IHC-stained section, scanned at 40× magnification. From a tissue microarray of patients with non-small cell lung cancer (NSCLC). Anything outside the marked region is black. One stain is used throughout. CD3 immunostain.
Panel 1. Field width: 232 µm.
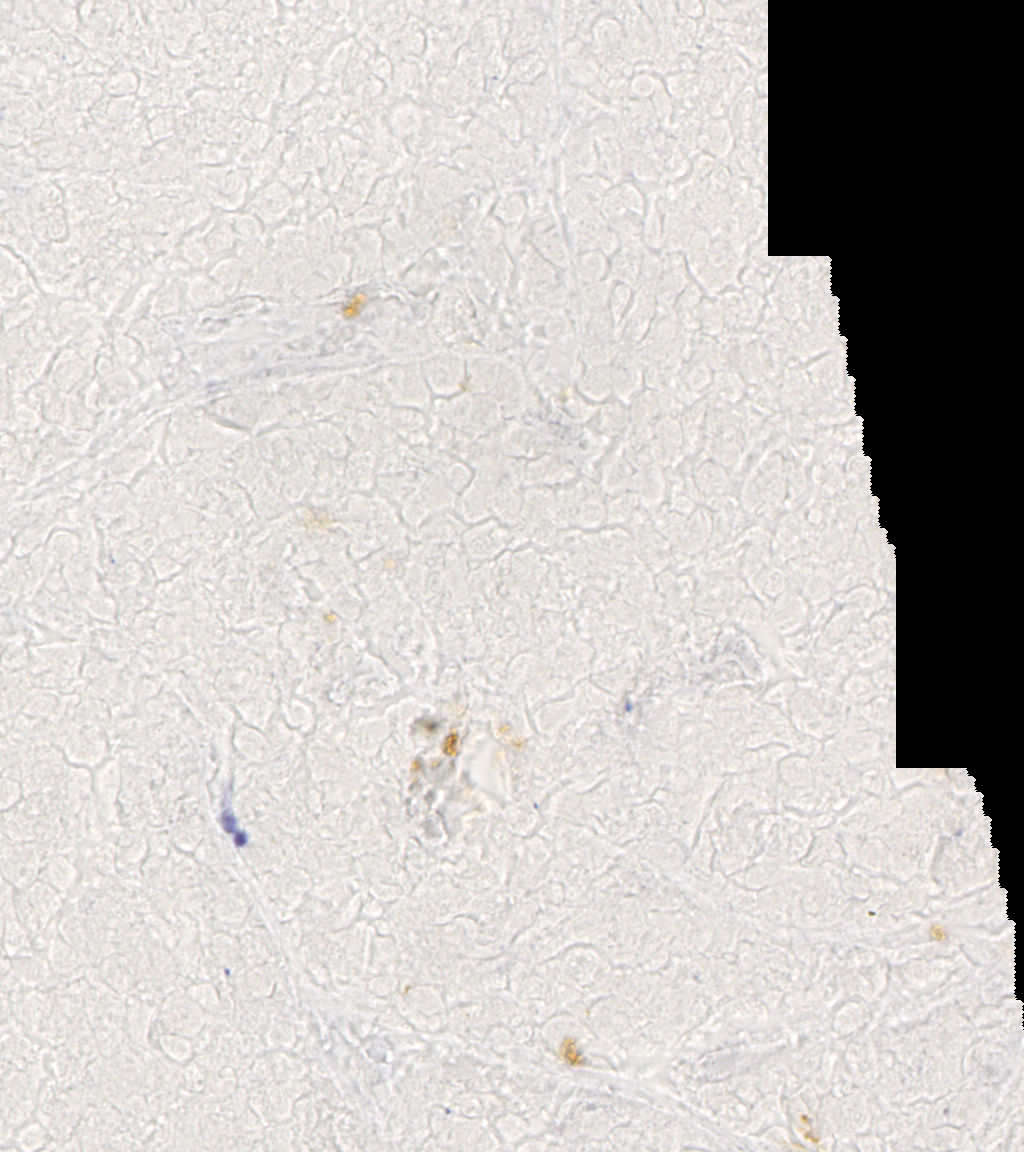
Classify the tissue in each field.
Necrotic tissue.
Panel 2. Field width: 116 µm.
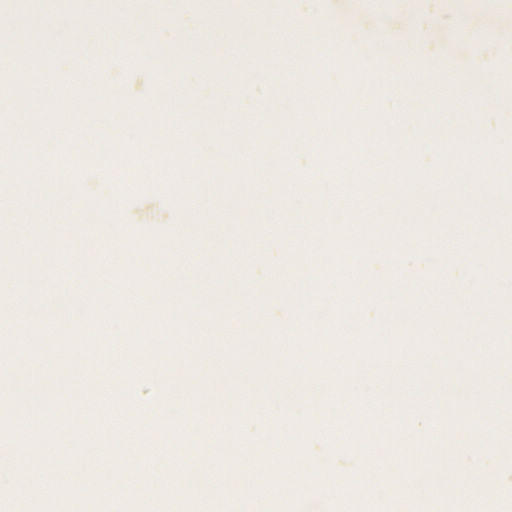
Background.
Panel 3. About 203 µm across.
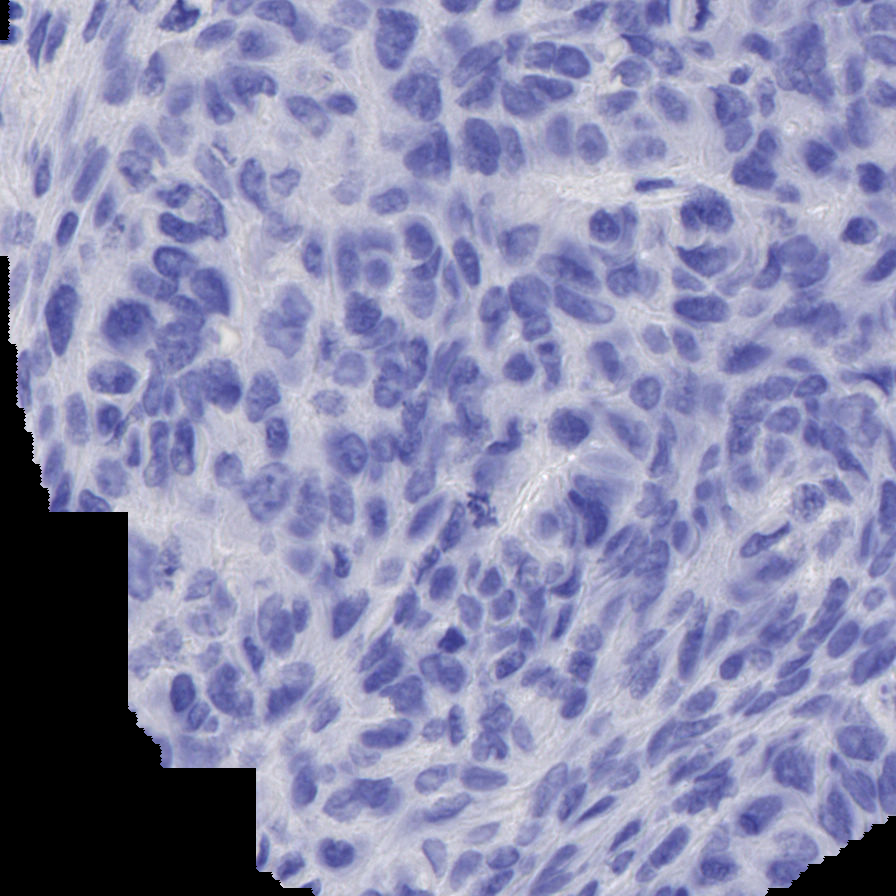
Tumor cells.